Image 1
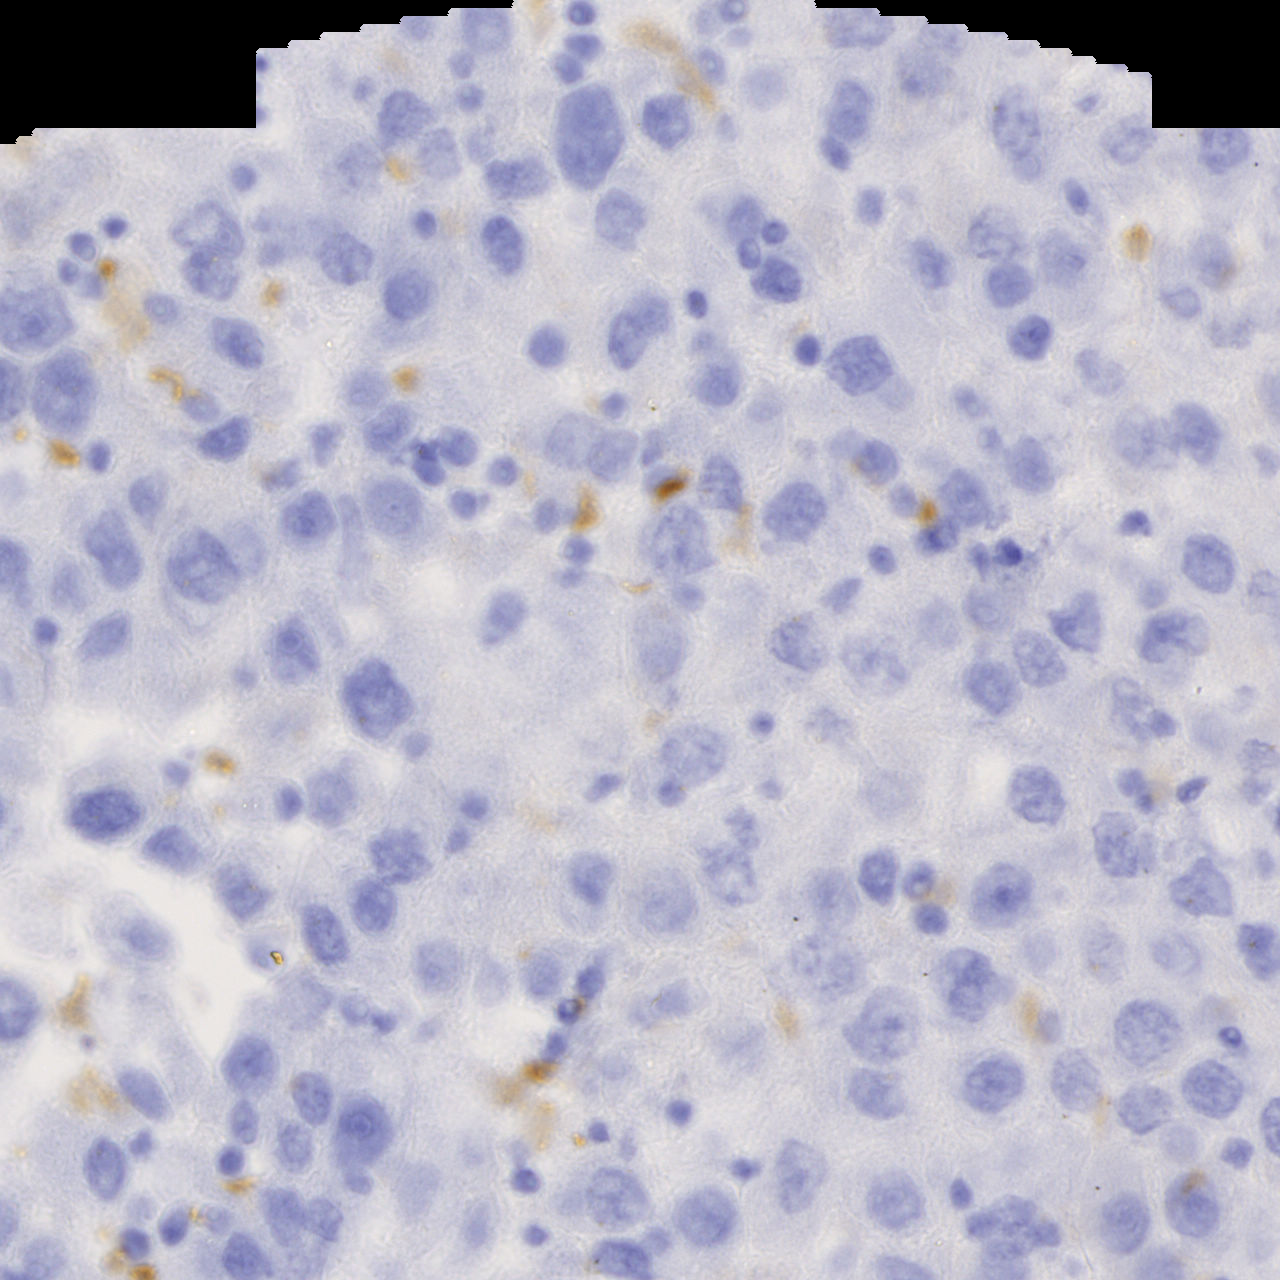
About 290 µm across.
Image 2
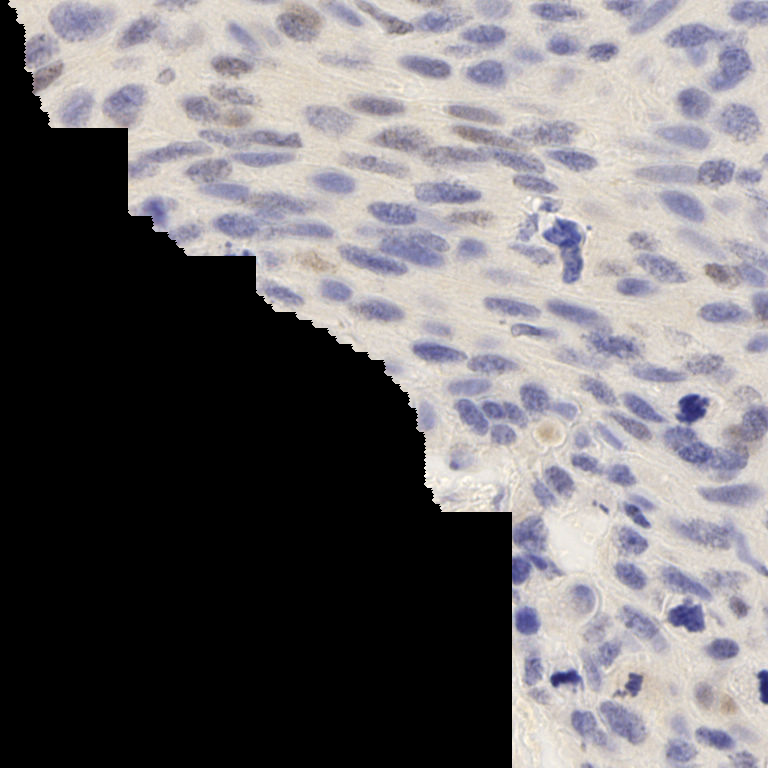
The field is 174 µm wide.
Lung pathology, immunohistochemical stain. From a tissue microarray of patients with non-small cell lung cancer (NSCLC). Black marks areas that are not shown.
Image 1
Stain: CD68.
Predominantly tumor.
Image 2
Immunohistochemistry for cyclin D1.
The field consists mainly of tumor.